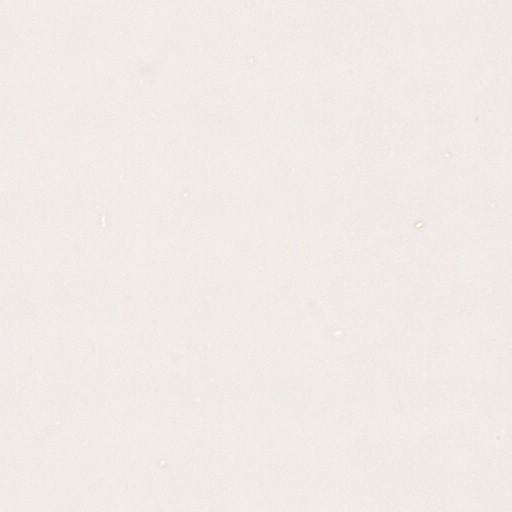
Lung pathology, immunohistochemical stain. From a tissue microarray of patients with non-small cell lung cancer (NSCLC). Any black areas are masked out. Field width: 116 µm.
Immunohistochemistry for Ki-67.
{"tissue": "background"}